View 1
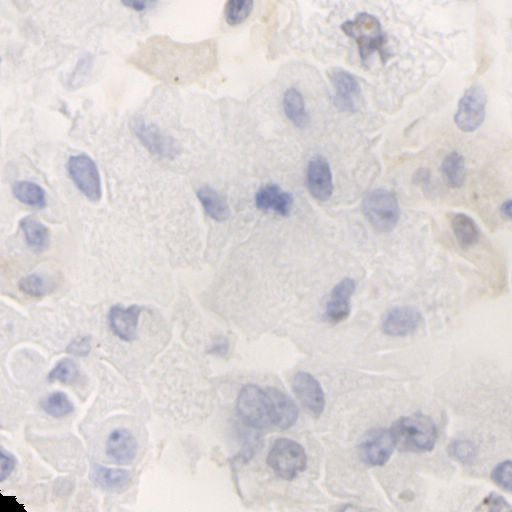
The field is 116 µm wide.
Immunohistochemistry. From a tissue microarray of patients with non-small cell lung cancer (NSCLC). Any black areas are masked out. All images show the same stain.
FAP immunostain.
Tumor cells.
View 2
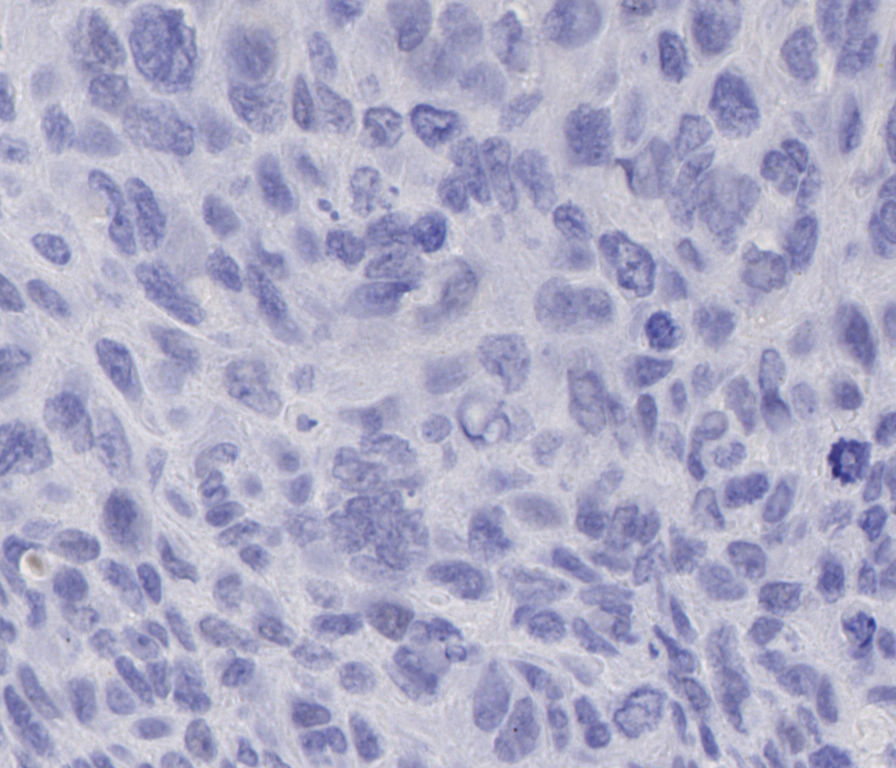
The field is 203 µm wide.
Tumor cells.
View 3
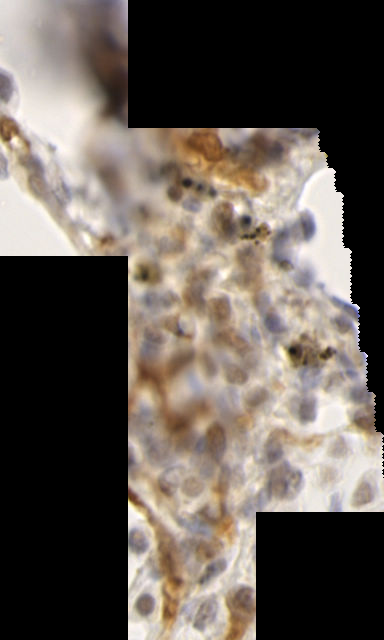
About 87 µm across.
The region was marked as alveolar tissue.
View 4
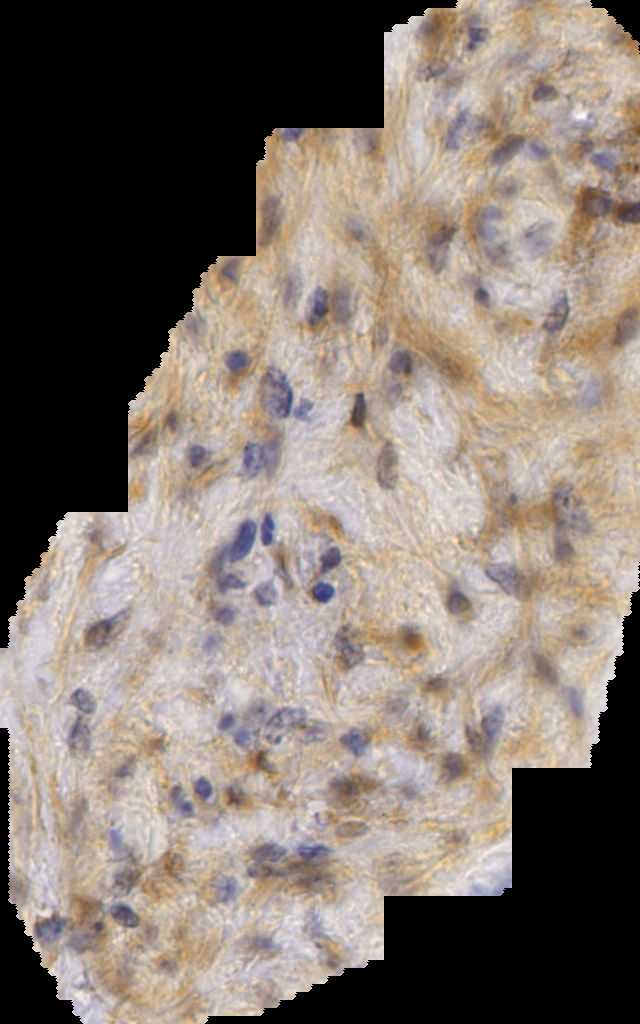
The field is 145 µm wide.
This field shows stromal tissue.
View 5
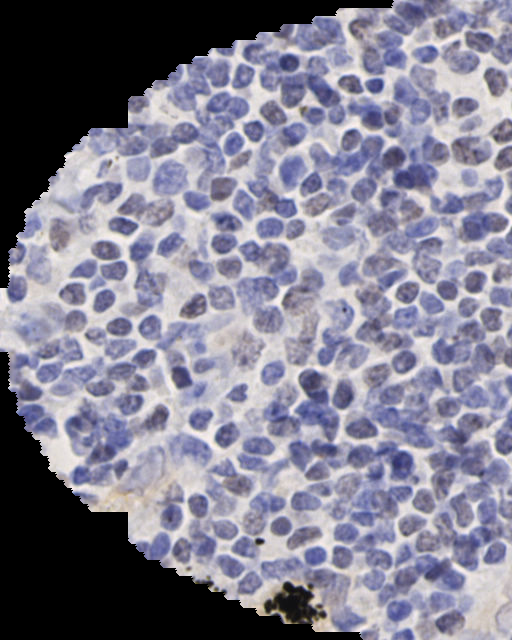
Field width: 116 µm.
Tissue type: immune cells.
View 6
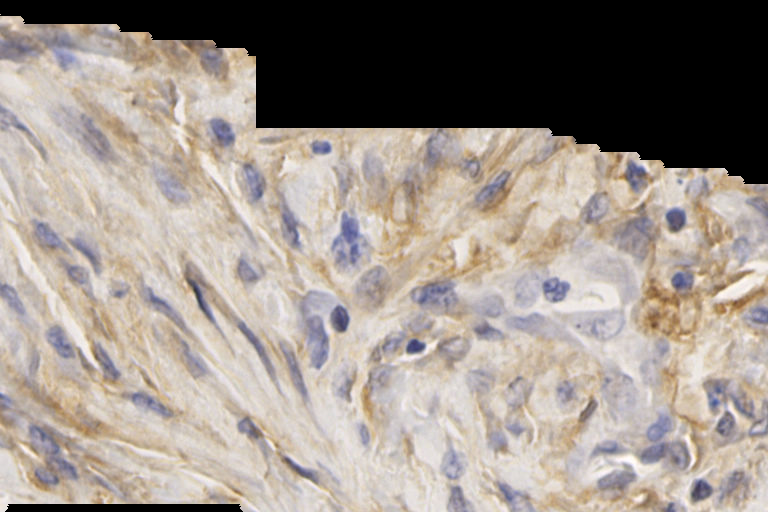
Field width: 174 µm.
This field shows stromal tissue.